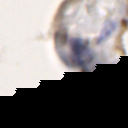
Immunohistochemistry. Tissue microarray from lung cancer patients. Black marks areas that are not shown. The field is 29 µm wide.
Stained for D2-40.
The field consists mainly of alveoli.